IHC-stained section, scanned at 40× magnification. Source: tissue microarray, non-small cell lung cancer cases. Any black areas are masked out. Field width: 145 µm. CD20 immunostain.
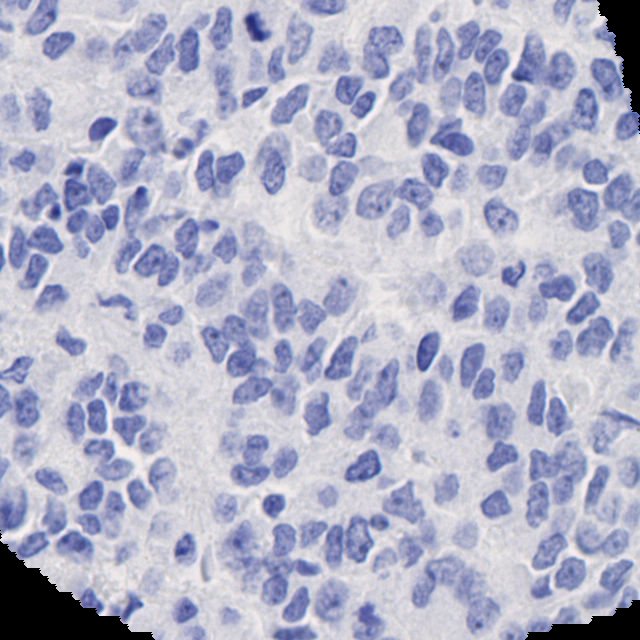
The region was marked as tumor tissue.